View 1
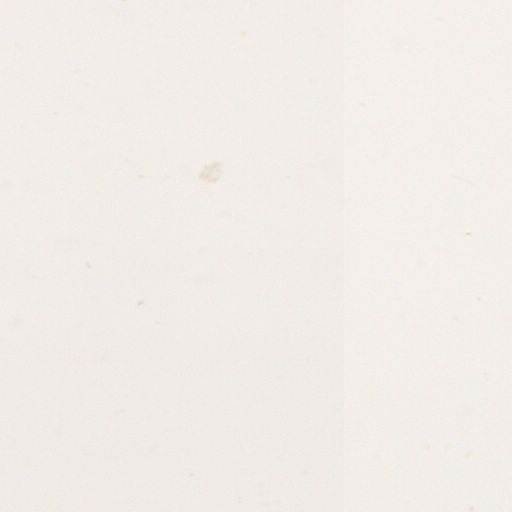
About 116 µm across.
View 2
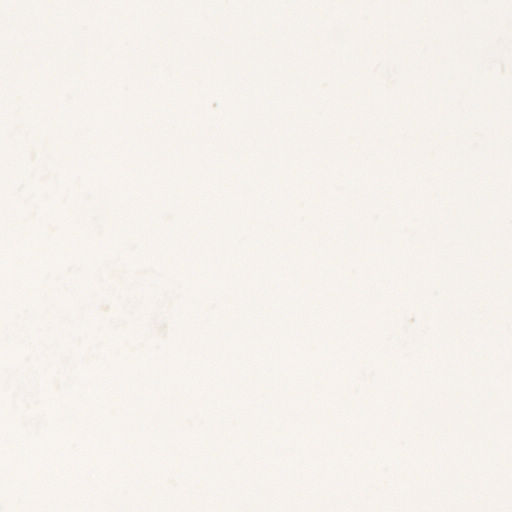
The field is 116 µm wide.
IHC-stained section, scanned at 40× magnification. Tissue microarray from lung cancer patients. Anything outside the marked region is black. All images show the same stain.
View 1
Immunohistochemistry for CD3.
{"tissue": "background"}
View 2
{"tissue": "background"}